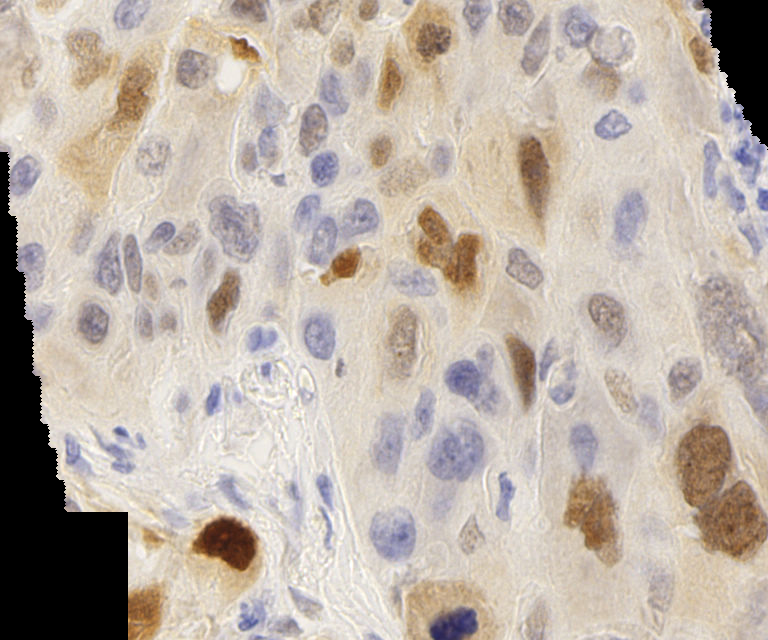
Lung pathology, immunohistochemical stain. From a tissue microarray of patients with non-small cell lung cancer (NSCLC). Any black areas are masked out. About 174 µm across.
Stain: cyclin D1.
Tumor tissue.